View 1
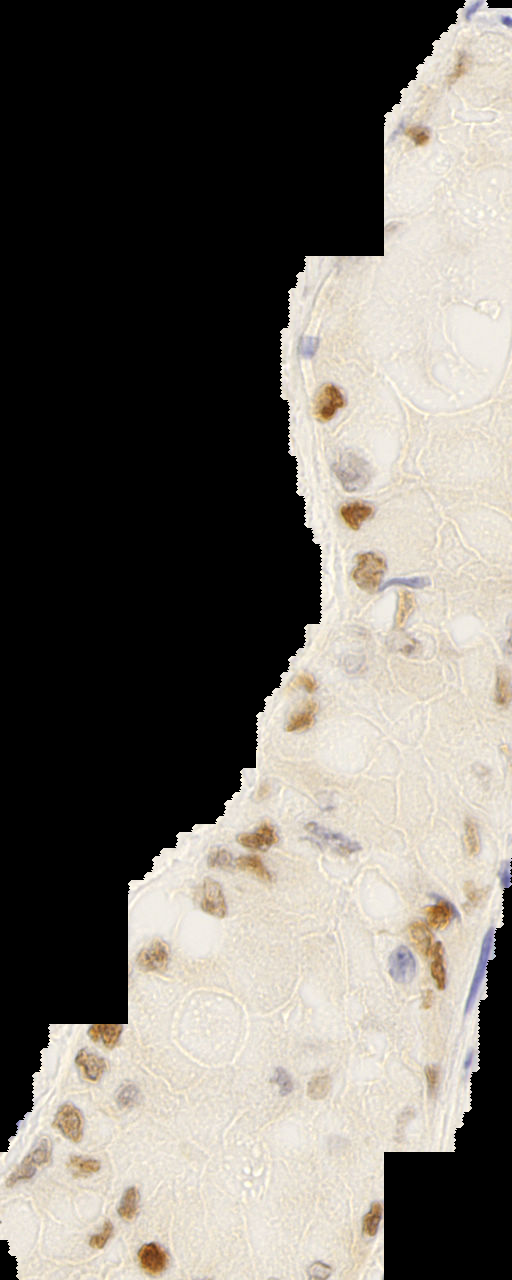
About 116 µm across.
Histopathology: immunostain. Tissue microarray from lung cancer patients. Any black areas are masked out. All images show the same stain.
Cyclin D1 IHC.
Tissue type: tumor cells.
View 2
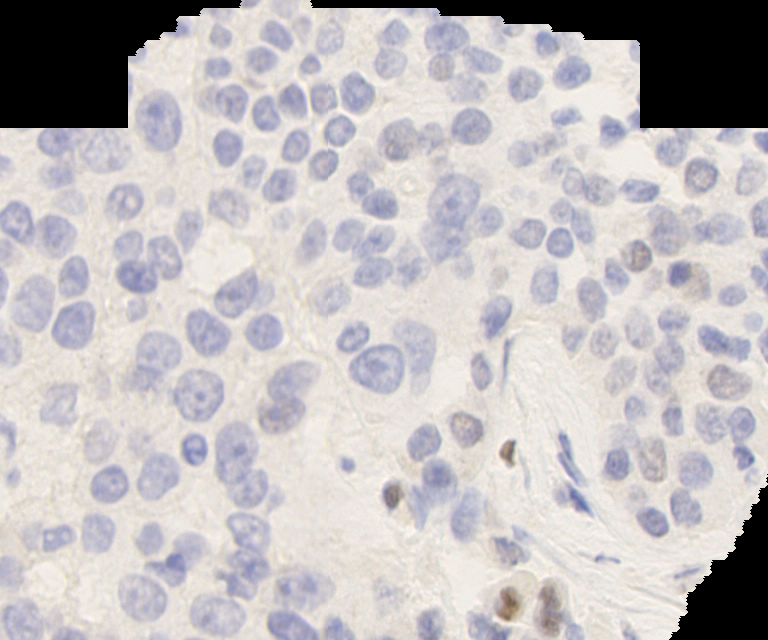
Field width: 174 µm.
Predominantly tumor cells.
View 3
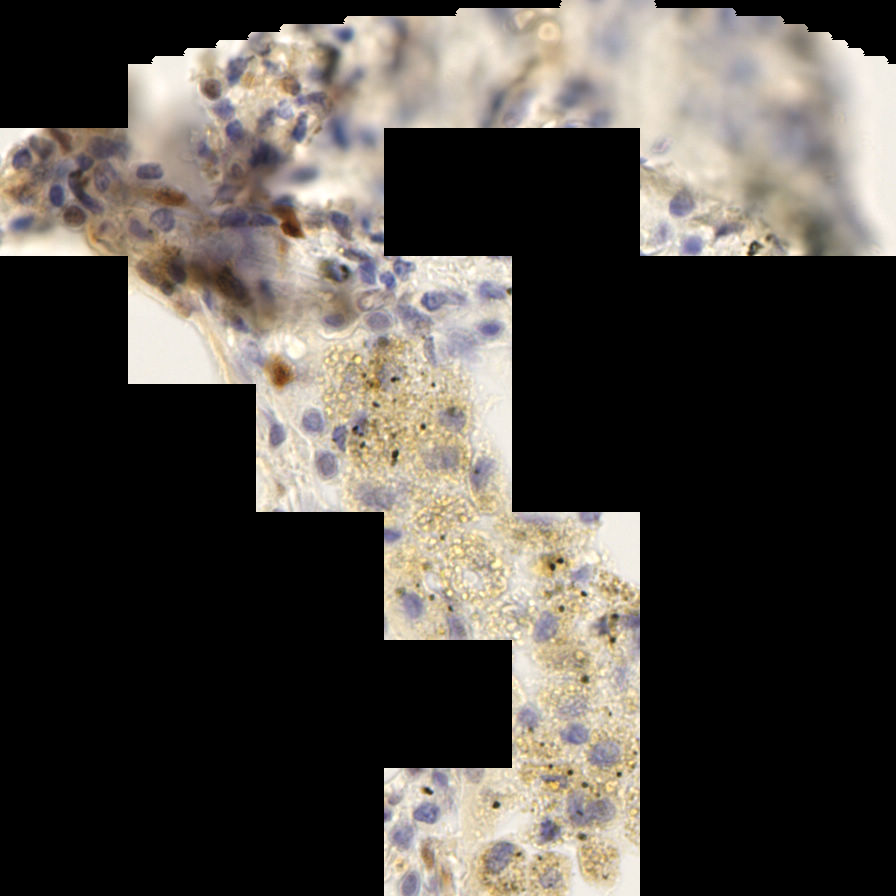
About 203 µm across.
Predominantly alveolar tissue.
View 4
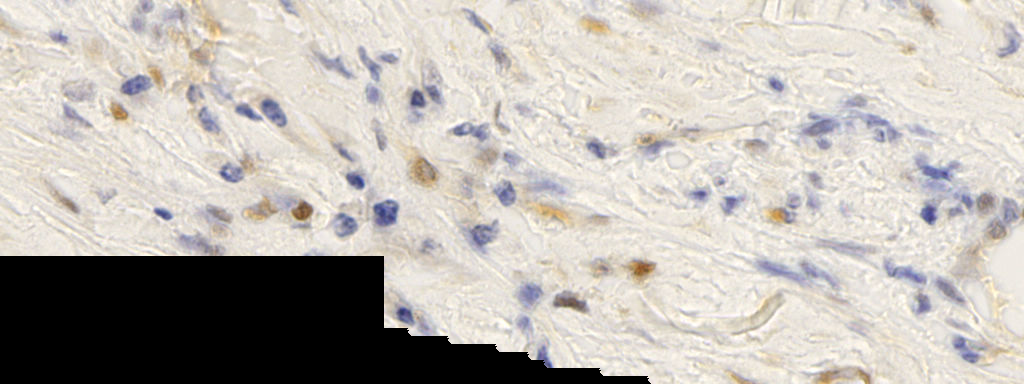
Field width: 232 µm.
Tissue type: stromal tissue.